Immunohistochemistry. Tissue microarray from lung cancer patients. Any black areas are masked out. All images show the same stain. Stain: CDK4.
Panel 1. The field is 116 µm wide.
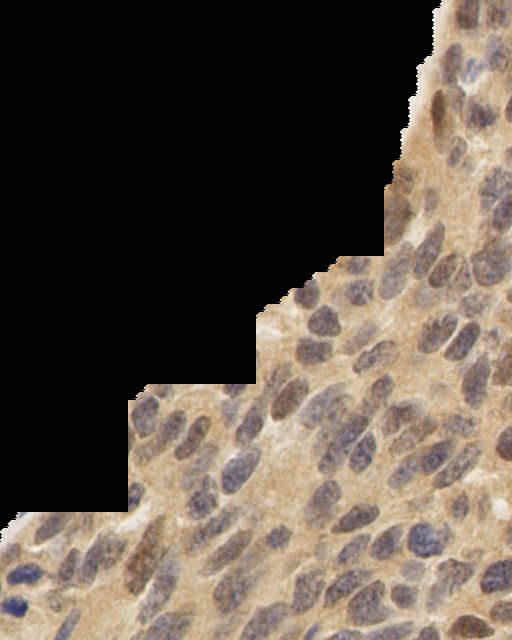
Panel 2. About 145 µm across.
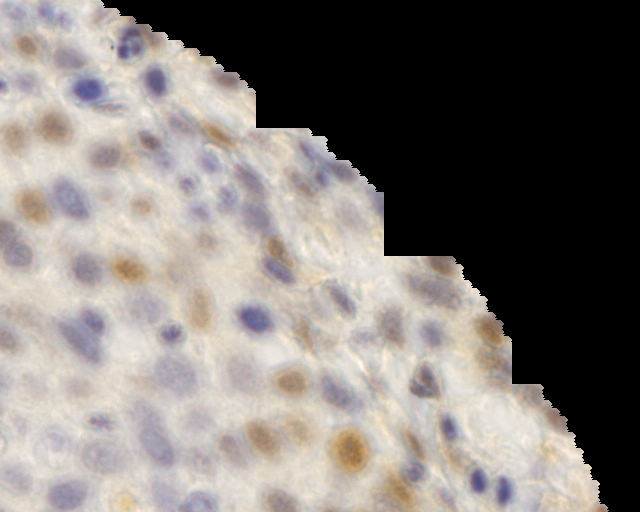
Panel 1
The region was marked as tumor tissue.
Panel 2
The field consists mainly of tumor tissue.